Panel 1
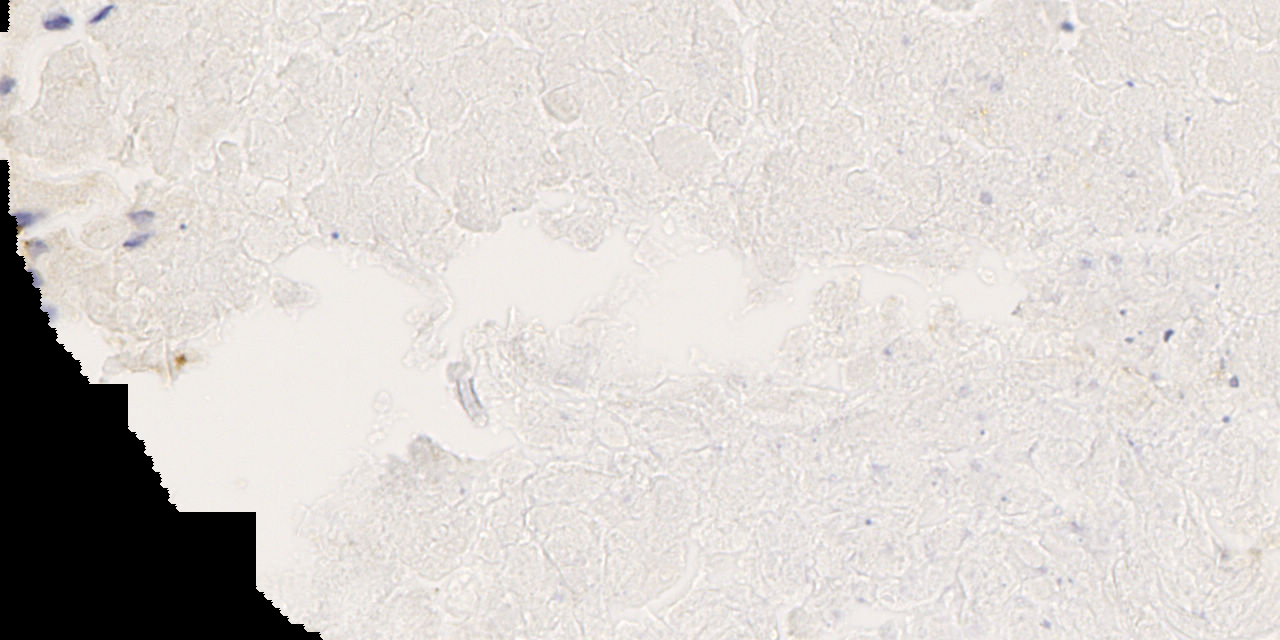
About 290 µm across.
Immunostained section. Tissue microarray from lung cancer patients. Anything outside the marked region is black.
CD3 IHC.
Predominantly necrosis.
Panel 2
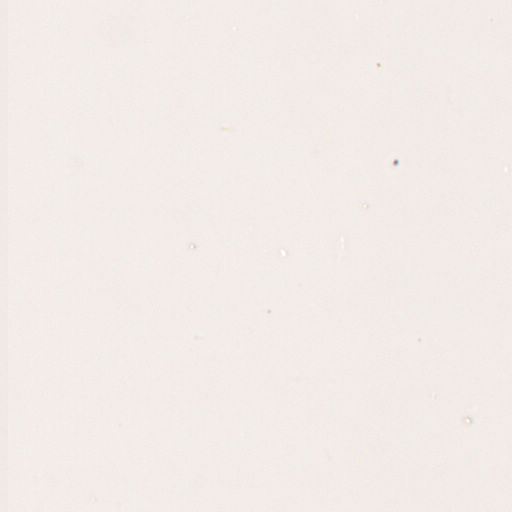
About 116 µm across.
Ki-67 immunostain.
Tissue type: background.
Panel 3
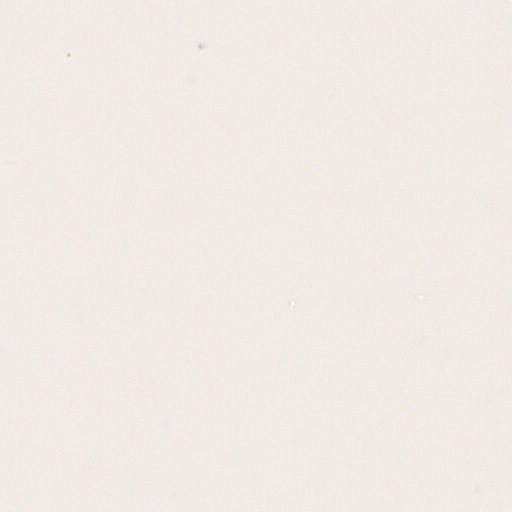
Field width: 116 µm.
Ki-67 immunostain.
Tissue type: background.
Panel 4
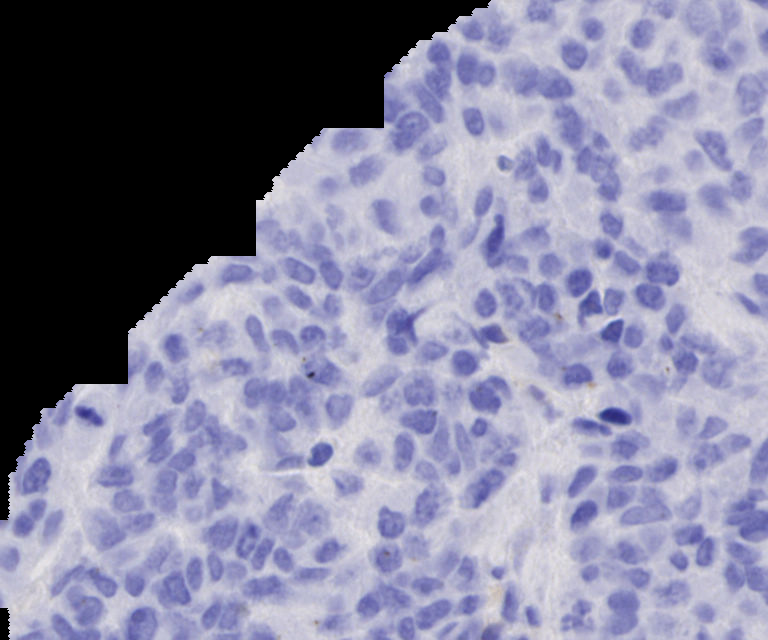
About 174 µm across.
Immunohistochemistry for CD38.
The field consists mainly of tumor.